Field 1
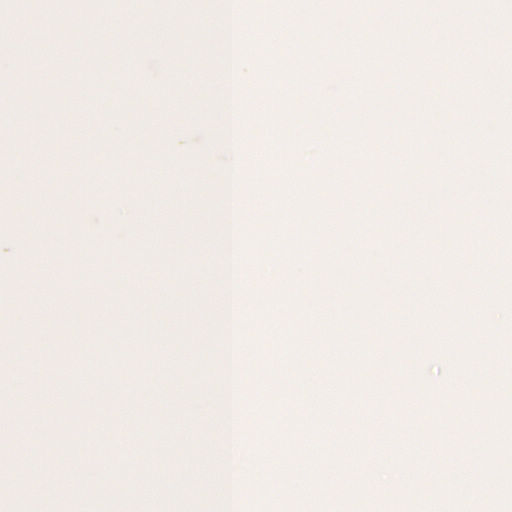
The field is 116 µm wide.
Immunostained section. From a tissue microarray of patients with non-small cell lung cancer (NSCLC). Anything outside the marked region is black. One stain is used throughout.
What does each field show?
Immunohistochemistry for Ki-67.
Background.
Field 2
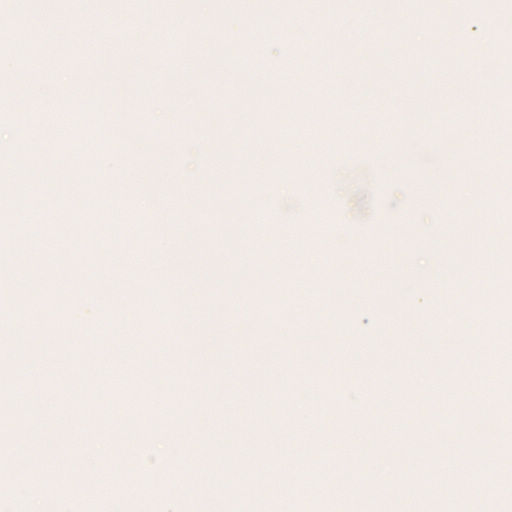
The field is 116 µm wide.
Background.
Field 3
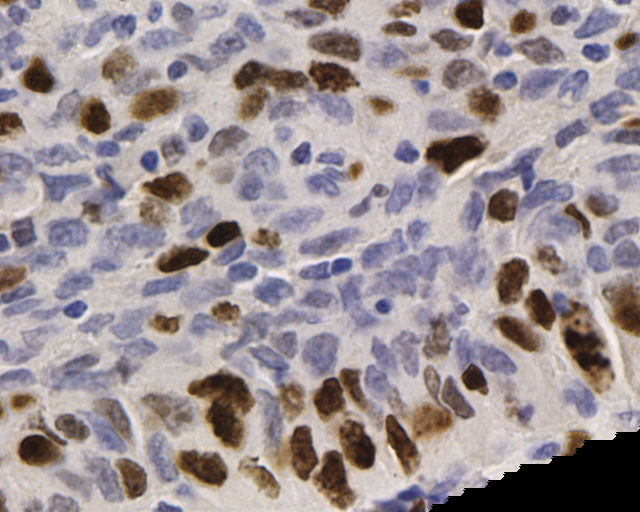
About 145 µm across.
Tumor tissue.
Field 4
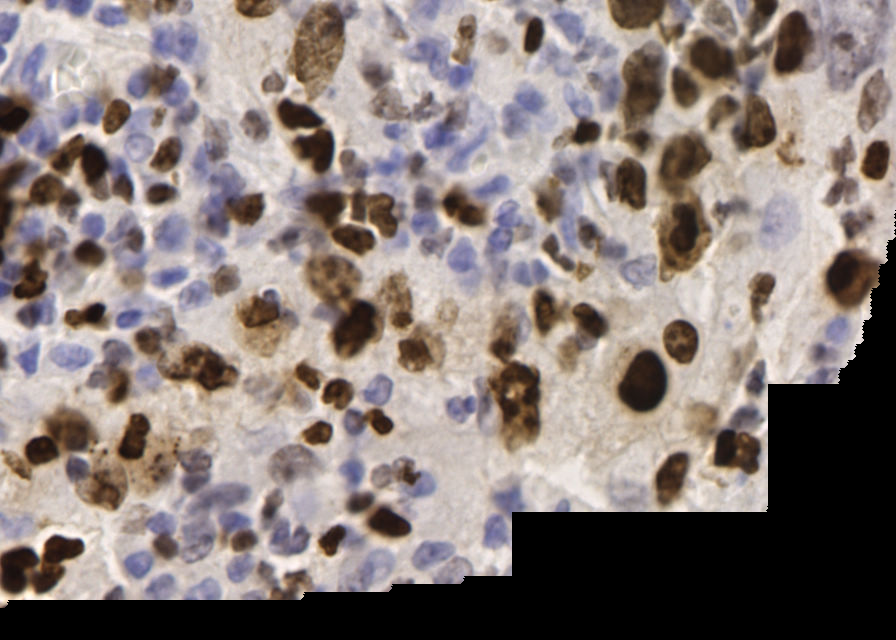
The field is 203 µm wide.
Tumor tissue.